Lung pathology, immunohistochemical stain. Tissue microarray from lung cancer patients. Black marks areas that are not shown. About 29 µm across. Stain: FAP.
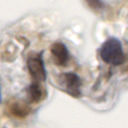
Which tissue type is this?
Alveolar tissue.